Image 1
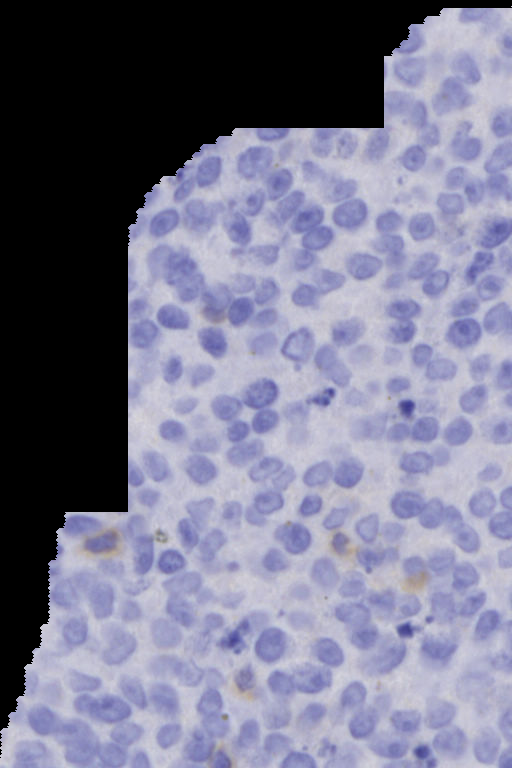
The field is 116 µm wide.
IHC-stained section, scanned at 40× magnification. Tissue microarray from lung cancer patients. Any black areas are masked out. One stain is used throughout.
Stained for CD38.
{"tissue": "tumor"}
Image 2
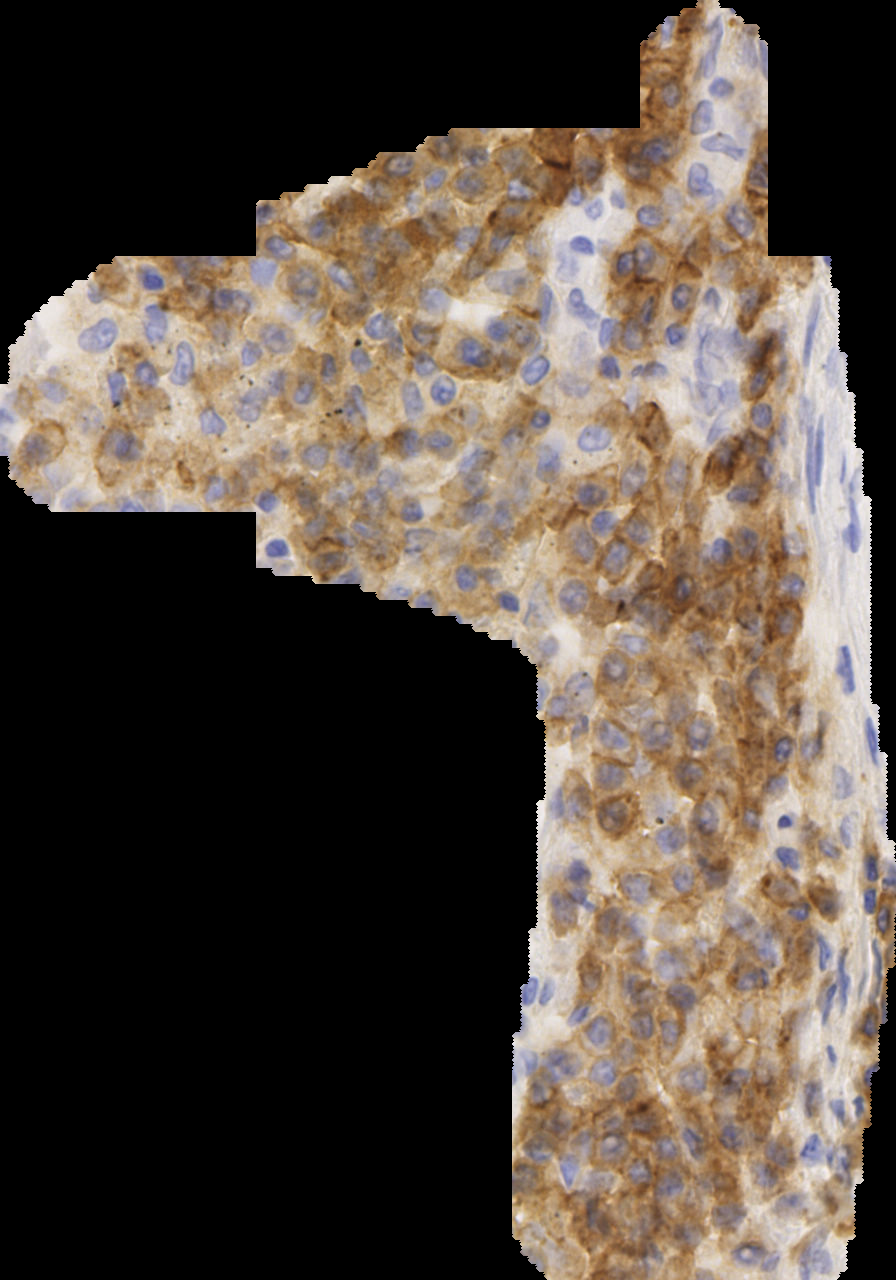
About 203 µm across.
{"tissue": "immune cells"}
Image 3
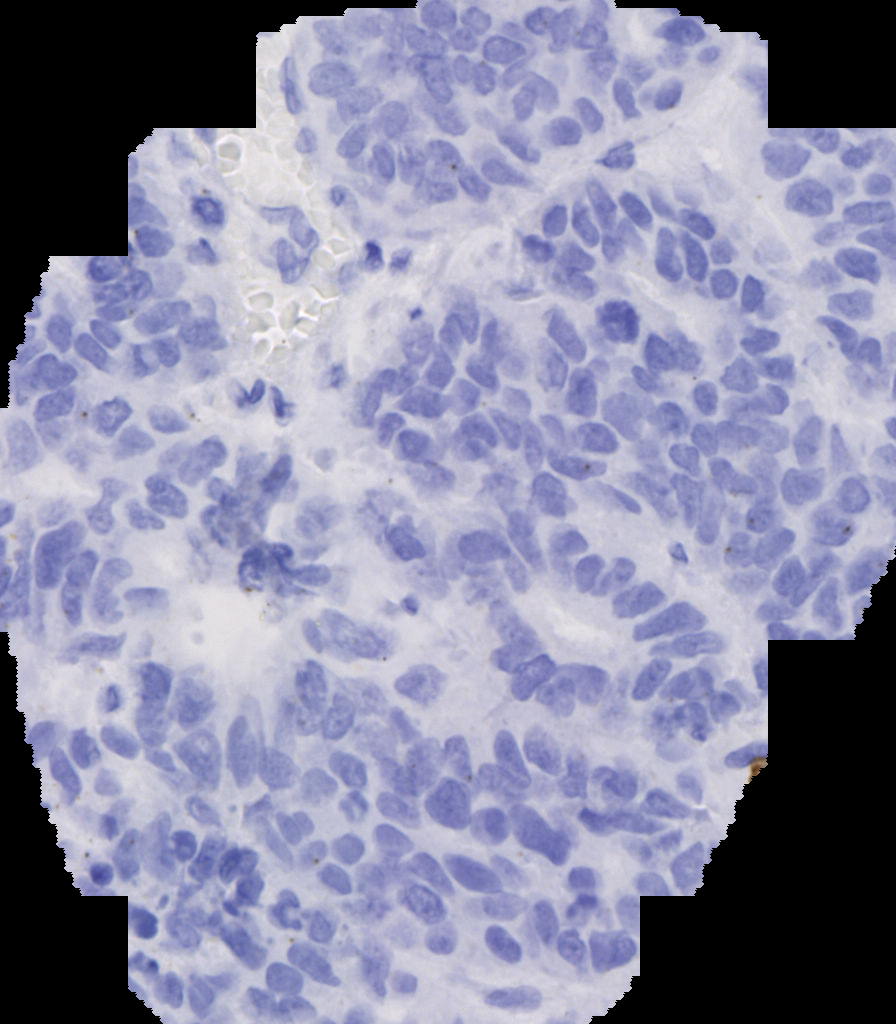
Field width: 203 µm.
{"tissue": "tumor"}